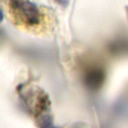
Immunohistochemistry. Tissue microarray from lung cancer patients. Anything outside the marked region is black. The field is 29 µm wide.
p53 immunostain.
The field consists mainly of alveoli.